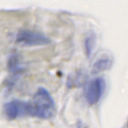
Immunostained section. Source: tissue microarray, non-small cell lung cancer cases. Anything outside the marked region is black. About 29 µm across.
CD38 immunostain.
Alveoli.